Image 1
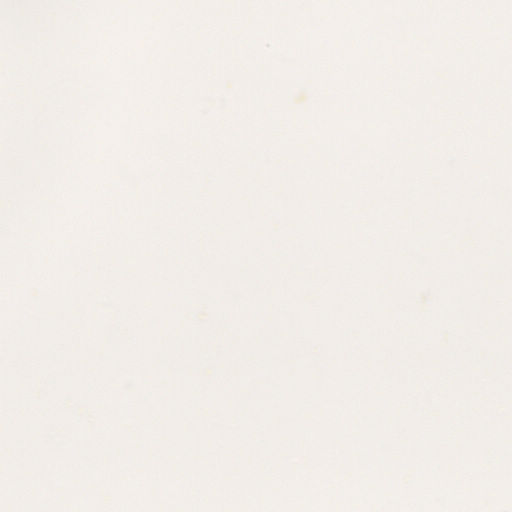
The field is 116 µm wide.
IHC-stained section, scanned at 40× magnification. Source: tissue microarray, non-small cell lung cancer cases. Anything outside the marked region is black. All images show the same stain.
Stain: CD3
Tissue: background
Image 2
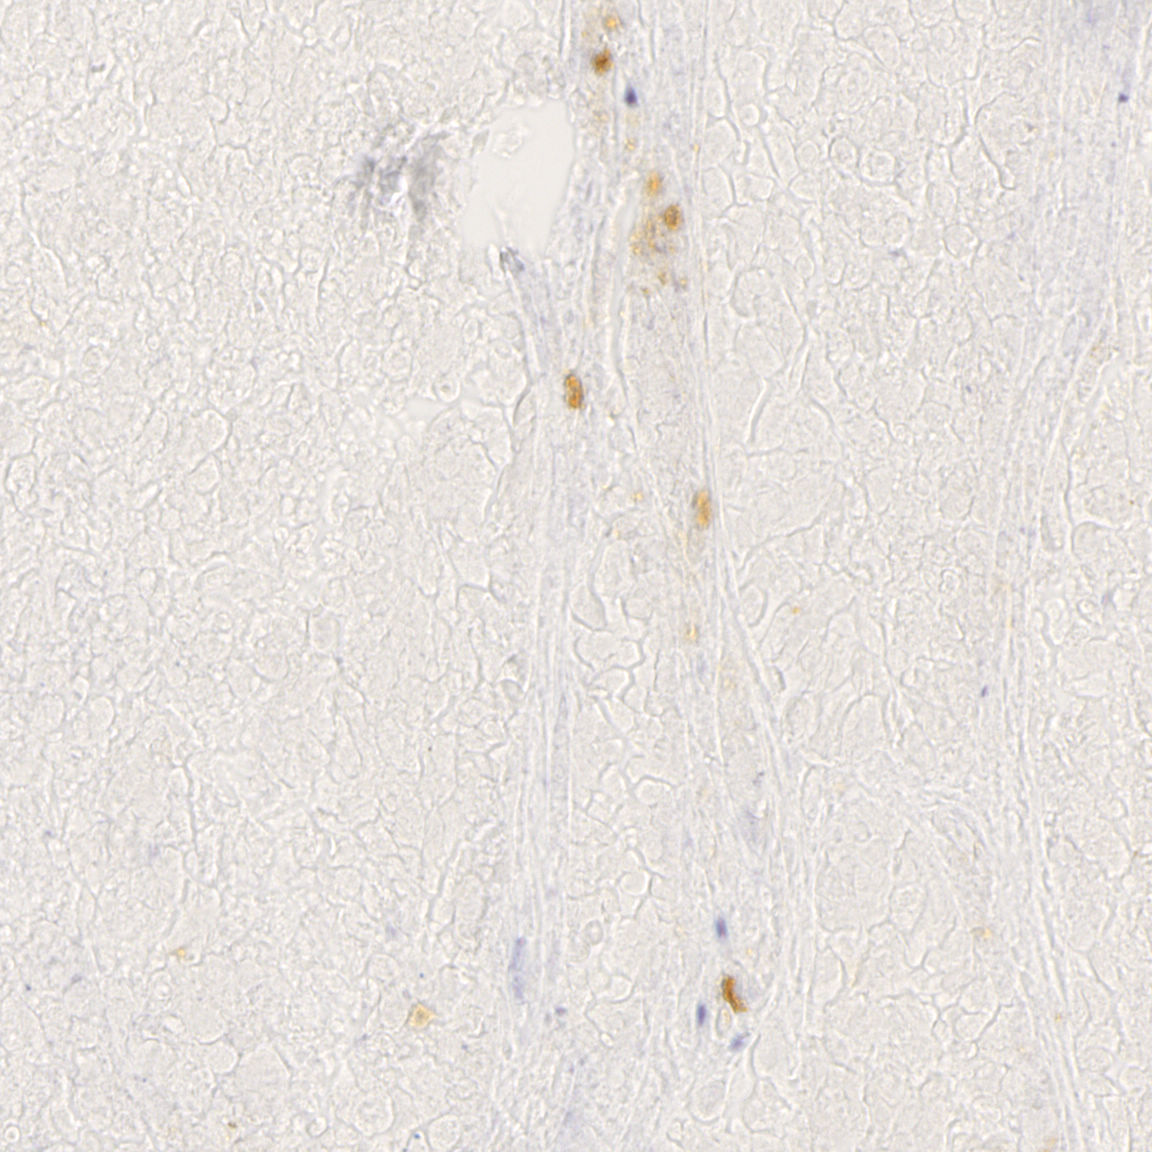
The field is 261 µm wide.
Tissue: necrosis
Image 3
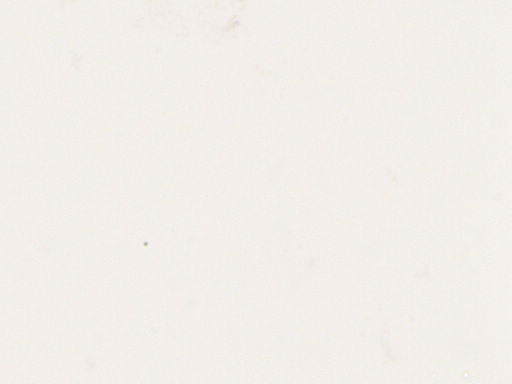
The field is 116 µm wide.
Tissue: background
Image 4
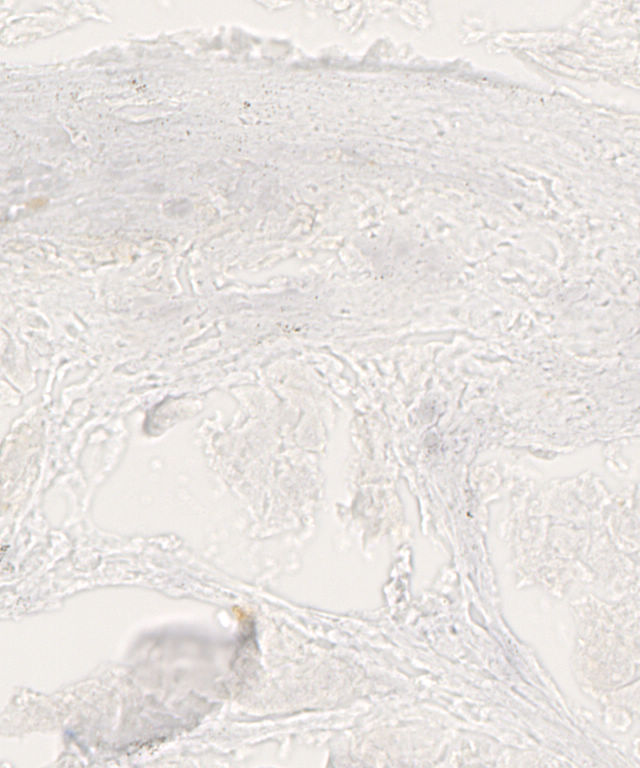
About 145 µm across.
Tissue: necrosis